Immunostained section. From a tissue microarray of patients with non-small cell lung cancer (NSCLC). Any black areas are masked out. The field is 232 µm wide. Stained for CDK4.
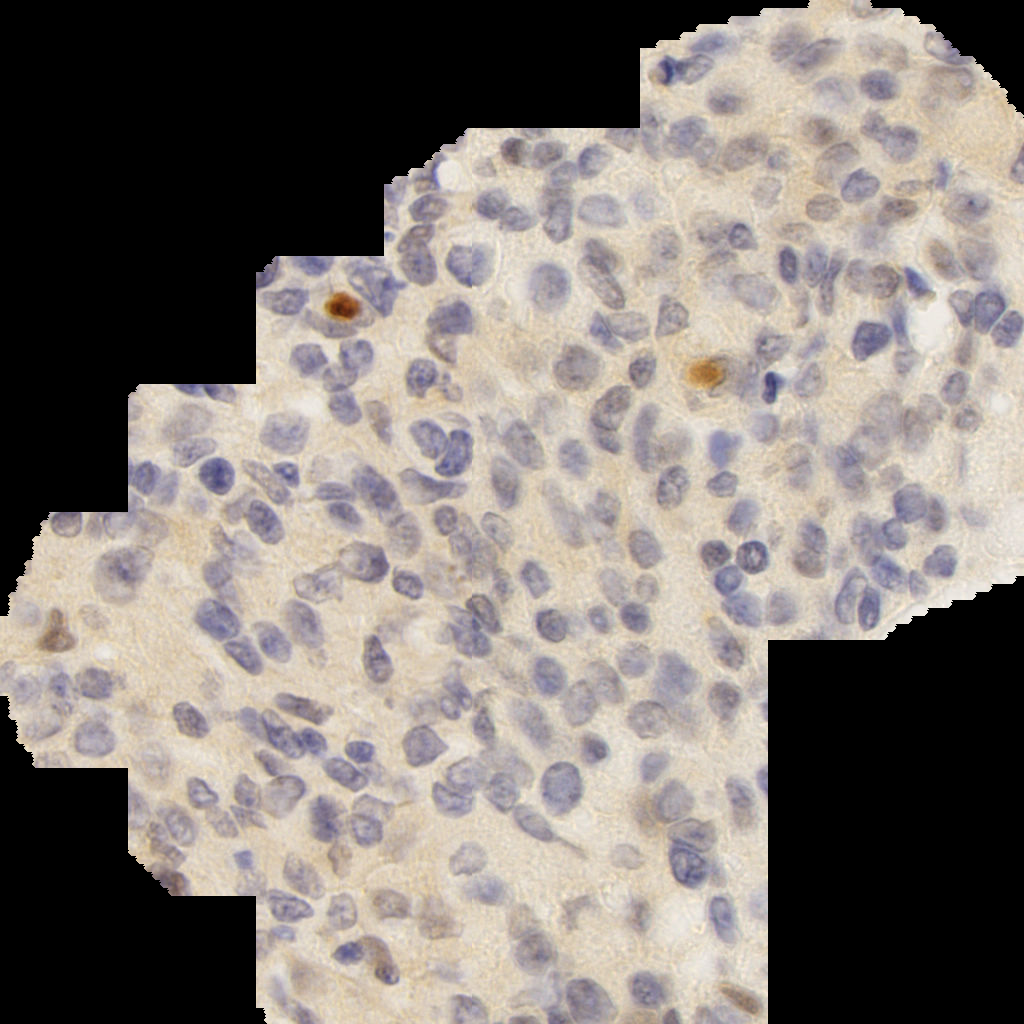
Predominantly tumor tissue.